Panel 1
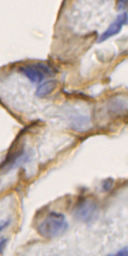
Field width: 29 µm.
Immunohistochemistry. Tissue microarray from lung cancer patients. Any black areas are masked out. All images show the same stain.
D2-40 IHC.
Predominantly alveolar tissue.
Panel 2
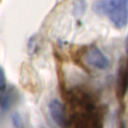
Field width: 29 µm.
The region was marked as alveolar tissue.
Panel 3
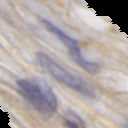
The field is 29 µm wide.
Tissue type: stromal tissue.